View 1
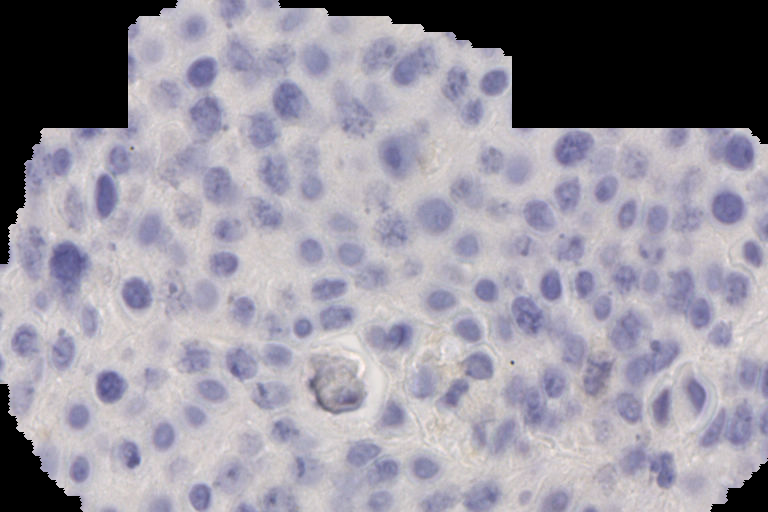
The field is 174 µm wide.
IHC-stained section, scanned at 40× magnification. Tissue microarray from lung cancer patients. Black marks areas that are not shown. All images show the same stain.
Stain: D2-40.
The region was marked as tumor cells.
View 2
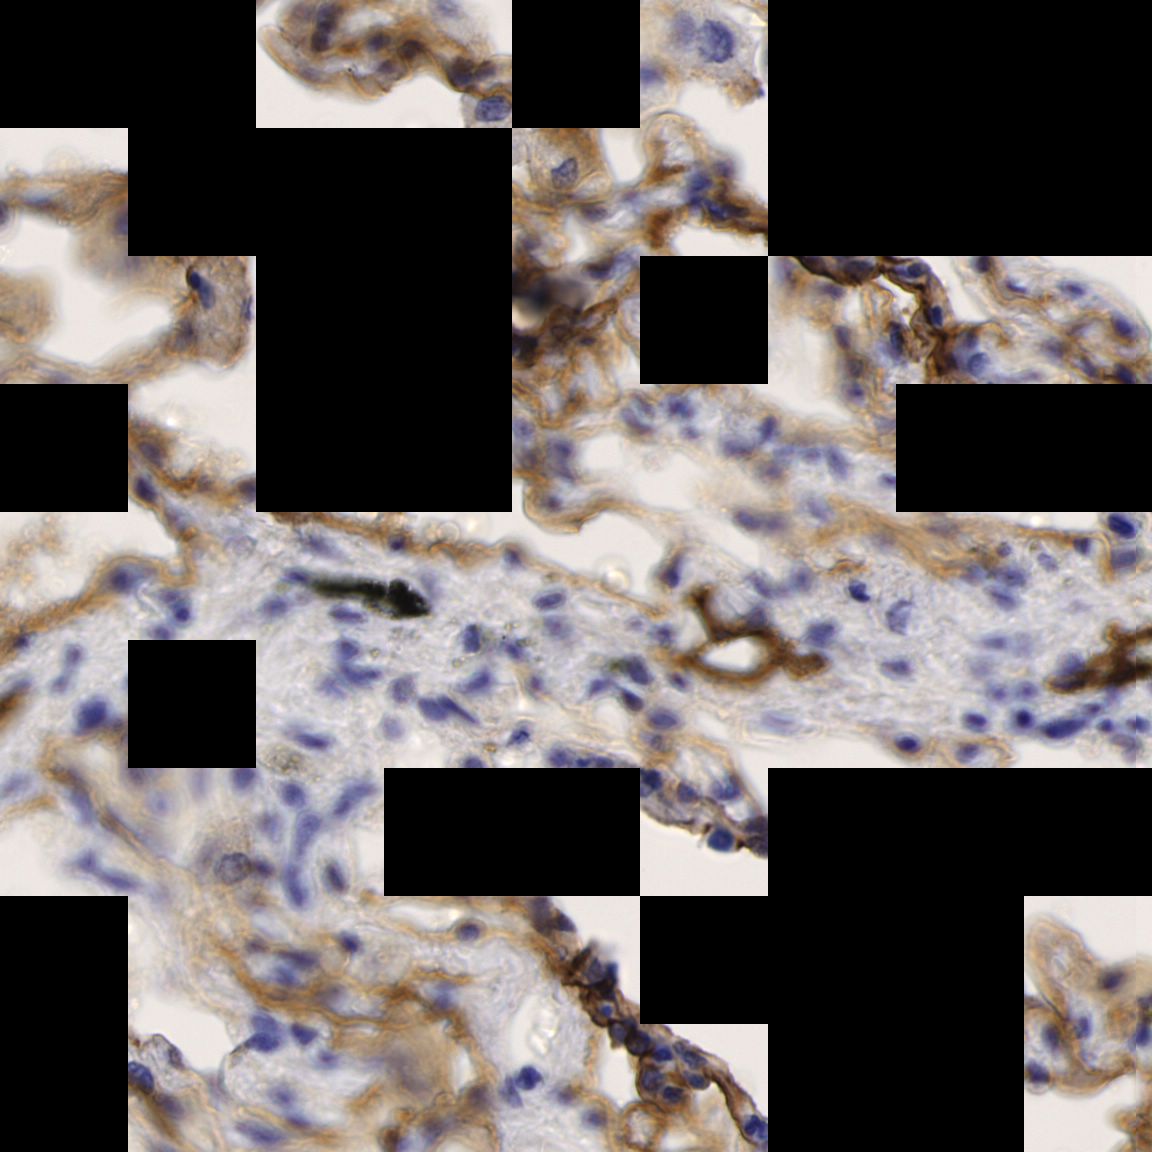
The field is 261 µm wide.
The field consists mainly of alveoli.